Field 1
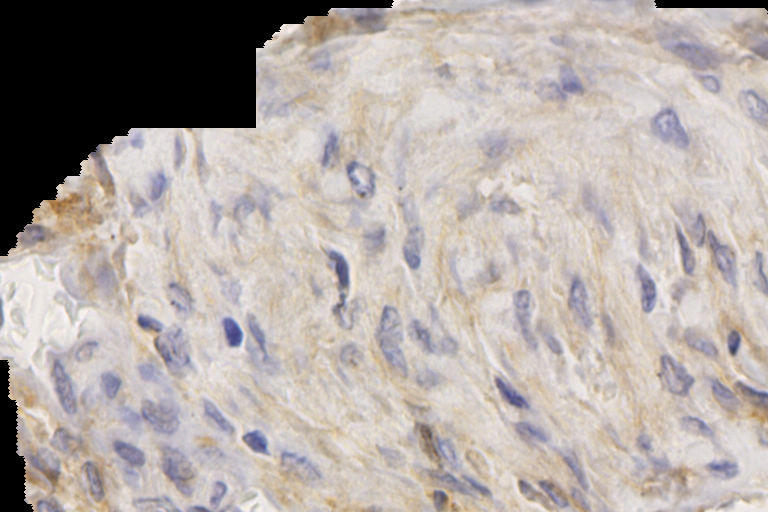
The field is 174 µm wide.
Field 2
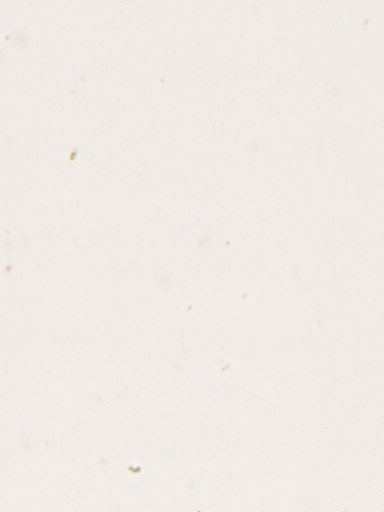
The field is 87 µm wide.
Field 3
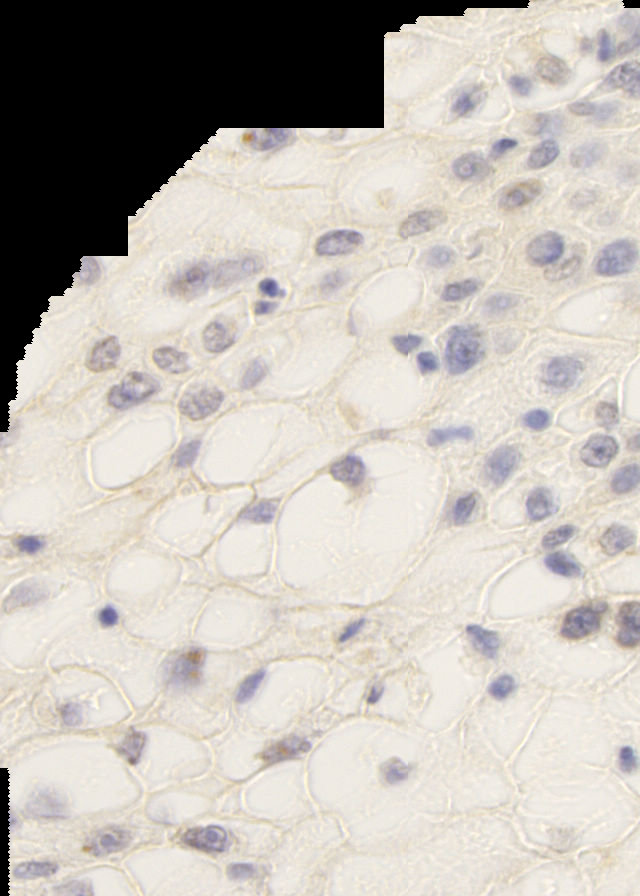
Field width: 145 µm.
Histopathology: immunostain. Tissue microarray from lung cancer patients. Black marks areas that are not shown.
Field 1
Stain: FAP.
Tissue type: stroma.
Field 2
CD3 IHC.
Tissue type: background.
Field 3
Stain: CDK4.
Tissue type: tumor tissue.